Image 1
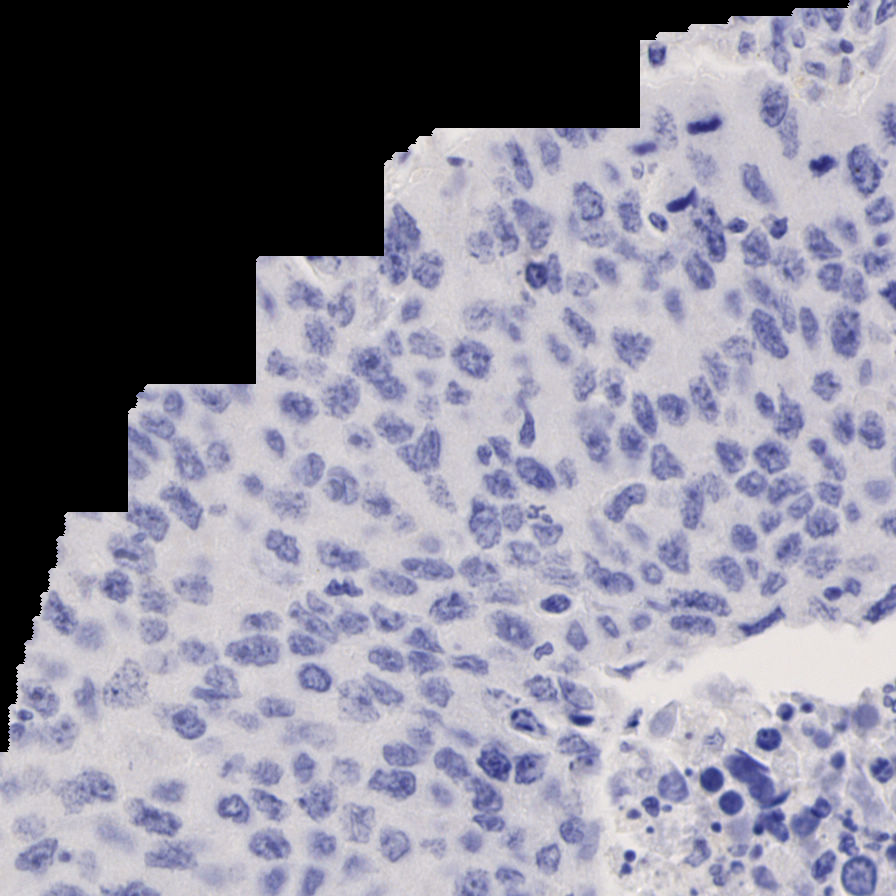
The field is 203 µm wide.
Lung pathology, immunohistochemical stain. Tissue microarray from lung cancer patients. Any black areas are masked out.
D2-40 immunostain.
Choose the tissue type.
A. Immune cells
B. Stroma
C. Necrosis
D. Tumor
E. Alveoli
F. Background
D. Tumor
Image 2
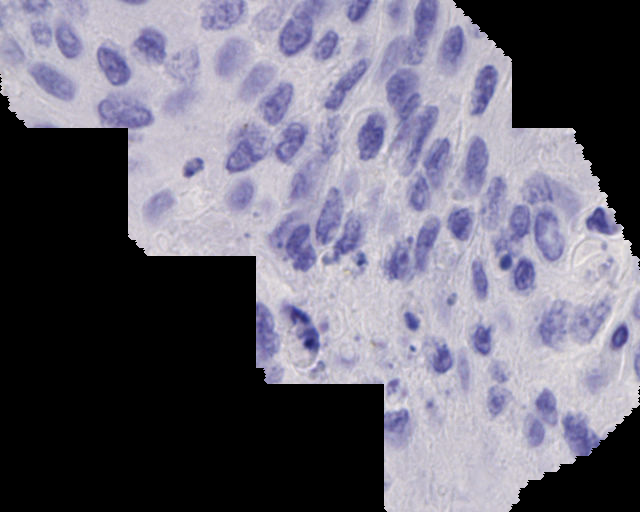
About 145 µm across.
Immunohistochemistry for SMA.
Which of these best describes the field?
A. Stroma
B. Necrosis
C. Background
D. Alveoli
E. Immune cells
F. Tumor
F. Tumor